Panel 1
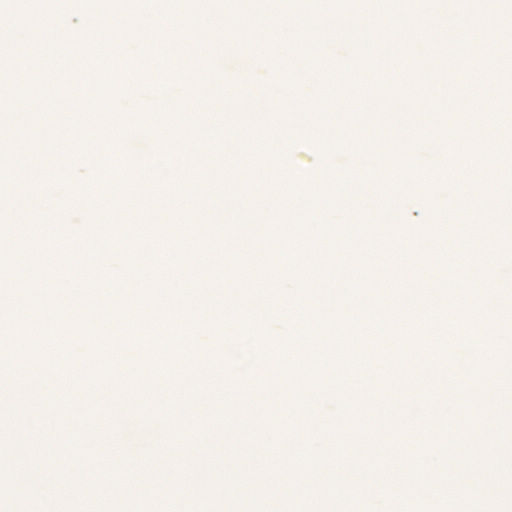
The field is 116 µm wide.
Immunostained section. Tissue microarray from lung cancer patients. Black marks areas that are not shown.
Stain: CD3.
Background.
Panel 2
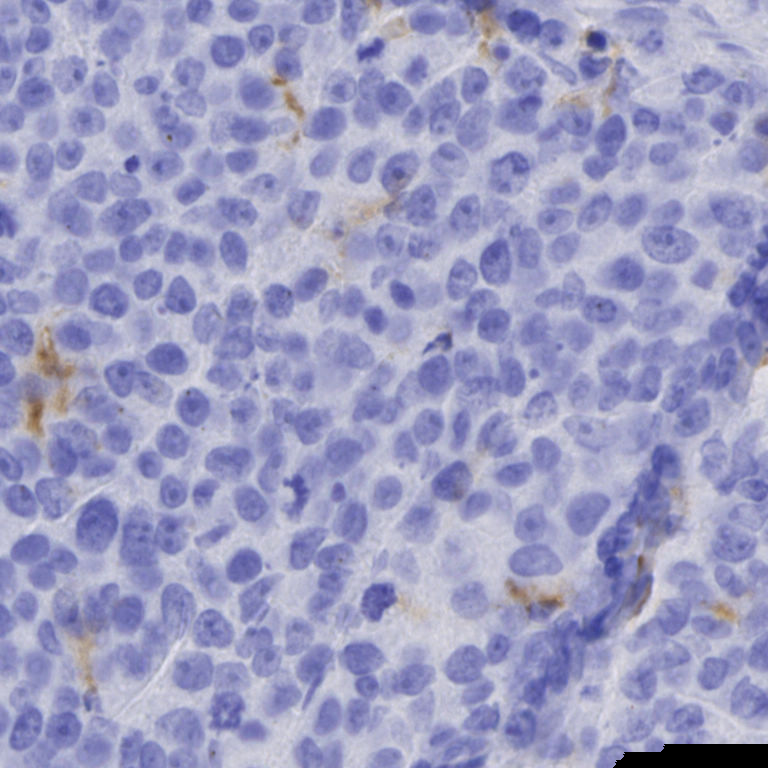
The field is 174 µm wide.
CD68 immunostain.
The field consists mainly of tumor tissue.
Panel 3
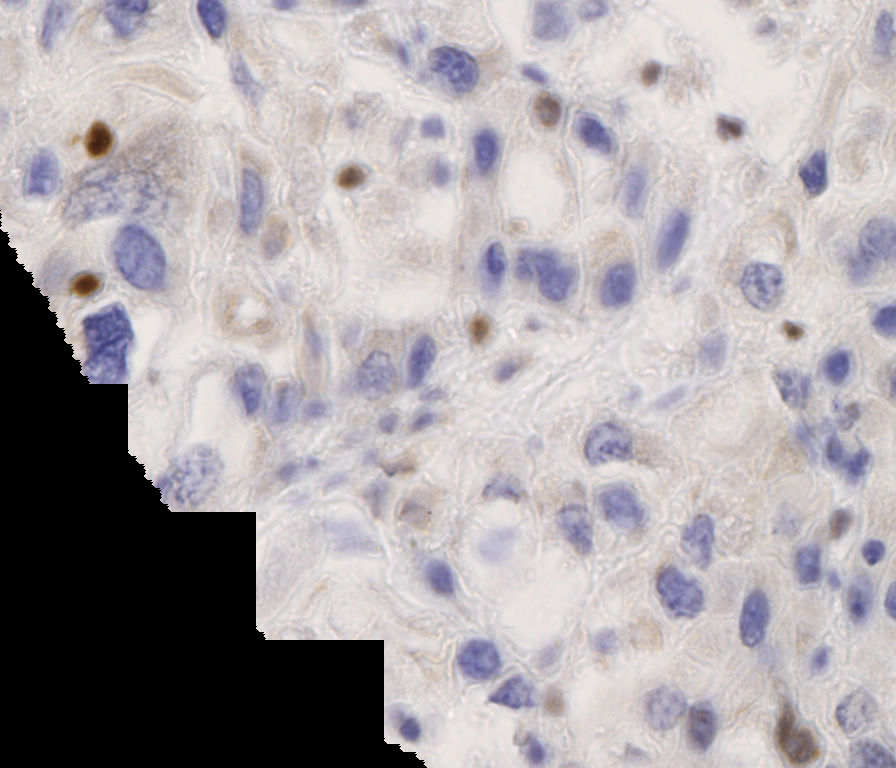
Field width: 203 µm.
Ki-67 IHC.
Tumor tissue.